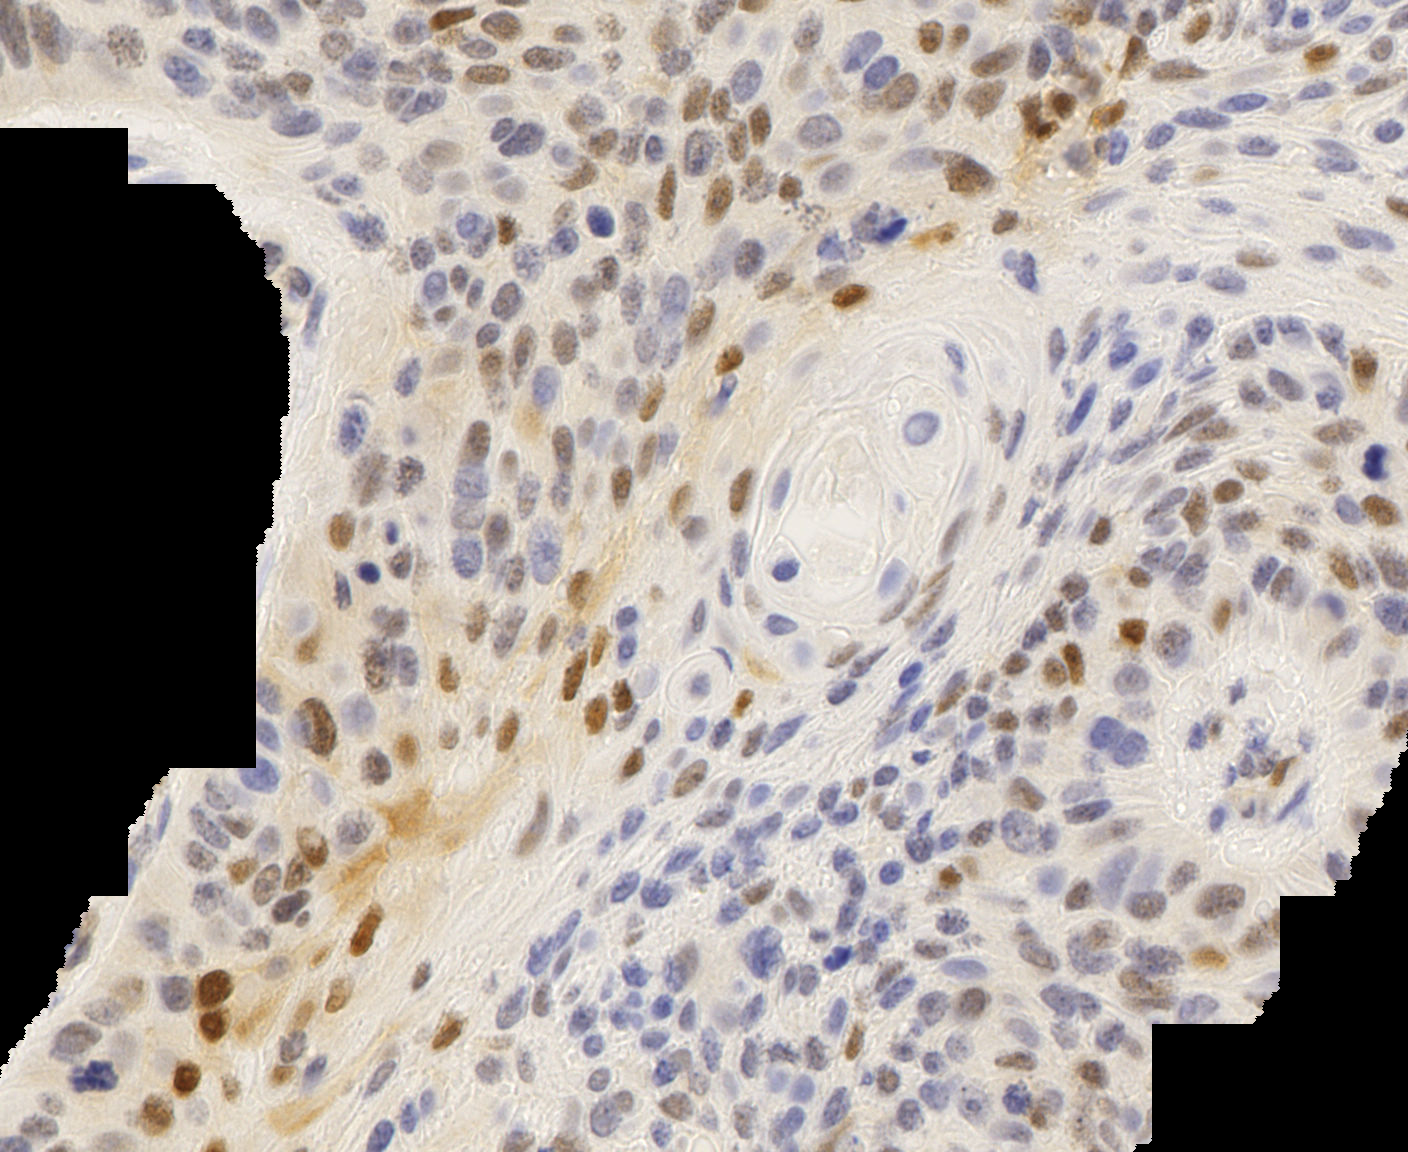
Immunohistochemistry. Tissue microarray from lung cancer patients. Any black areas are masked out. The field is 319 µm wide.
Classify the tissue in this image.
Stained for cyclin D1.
Tumor tissue.